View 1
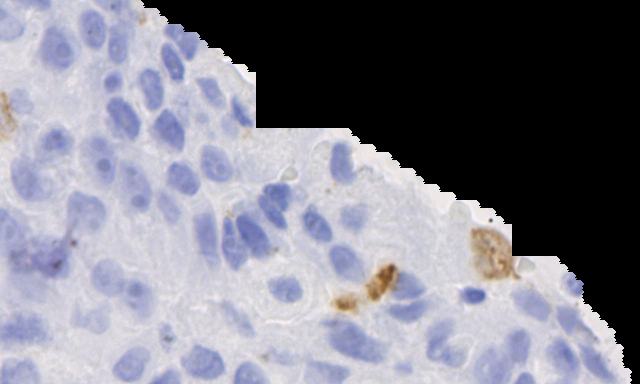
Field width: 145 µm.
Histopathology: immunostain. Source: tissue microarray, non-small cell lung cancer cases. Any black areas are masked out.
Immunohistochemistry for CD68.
Predominantly tumor.
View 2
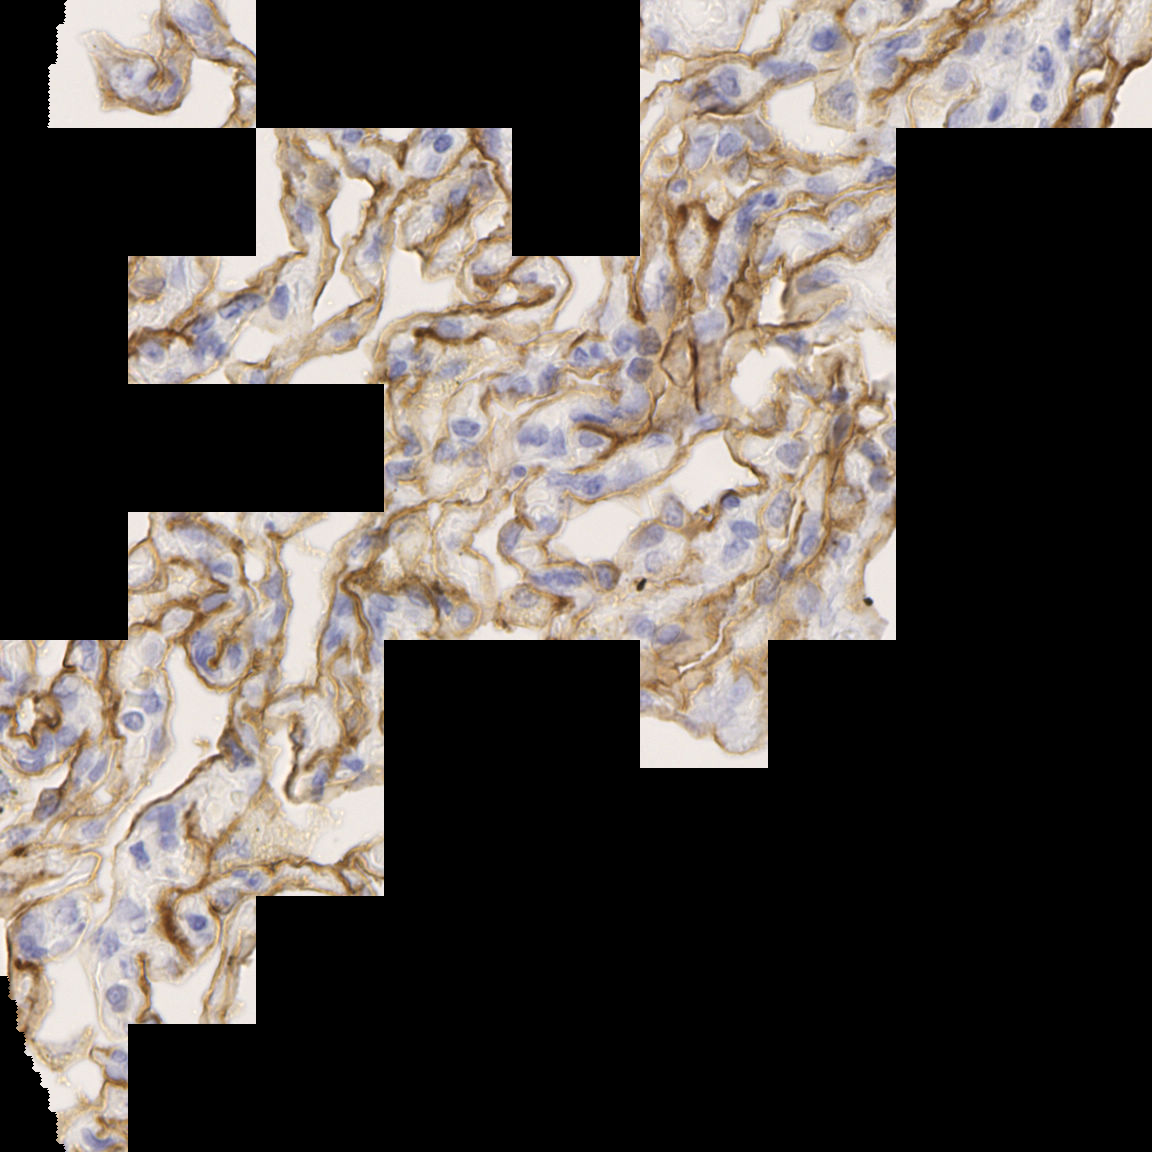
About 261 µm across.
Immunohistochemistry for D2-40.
Tissue type: alveoli.
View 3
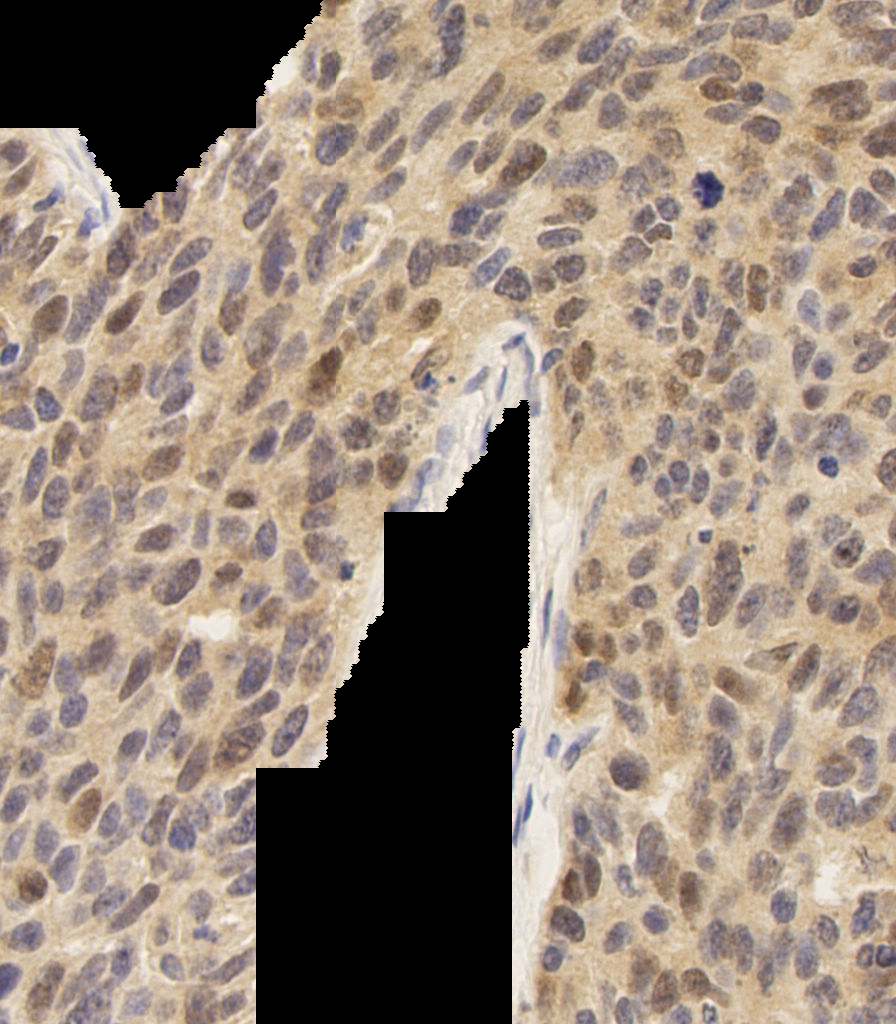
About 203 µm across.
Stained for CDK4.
Tumor.